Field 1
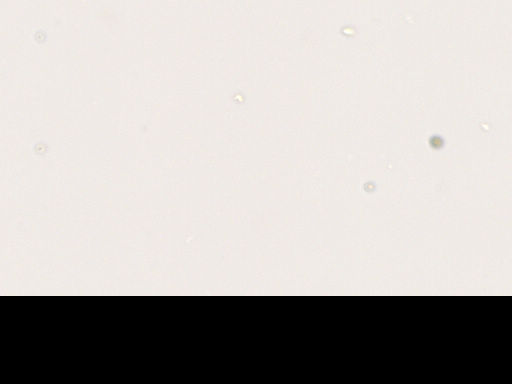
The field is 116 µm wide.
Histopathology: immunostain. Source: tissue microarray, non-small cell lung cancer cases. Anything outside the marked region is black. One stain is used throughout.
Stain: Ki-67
Tissue: background
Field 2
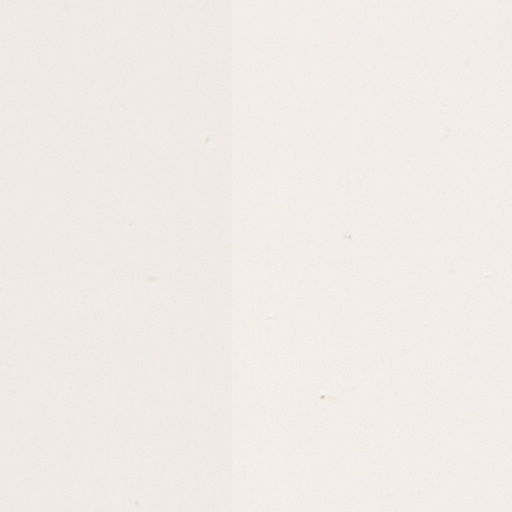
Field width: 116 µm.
Tissue: background
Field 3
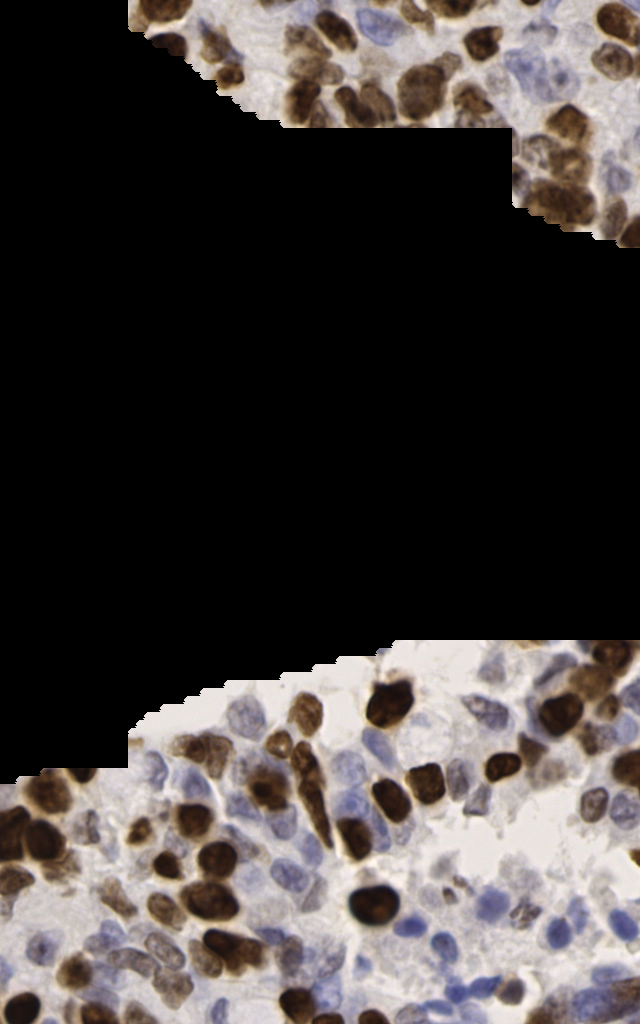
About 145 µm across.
Tissue: tumor